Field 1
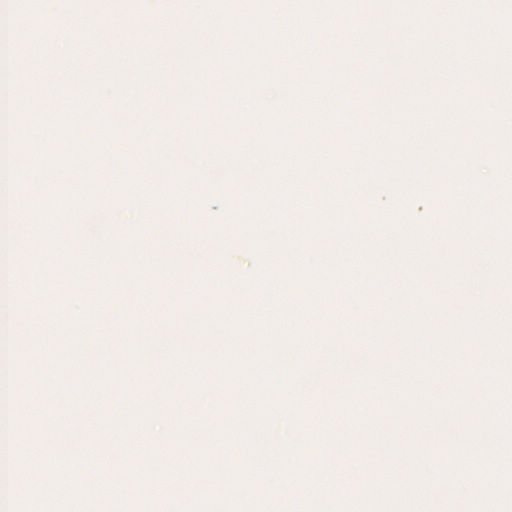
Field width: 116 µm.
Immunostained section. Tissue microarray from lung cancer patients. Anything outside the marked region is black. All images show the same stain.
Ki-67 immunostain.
Labeled "background".
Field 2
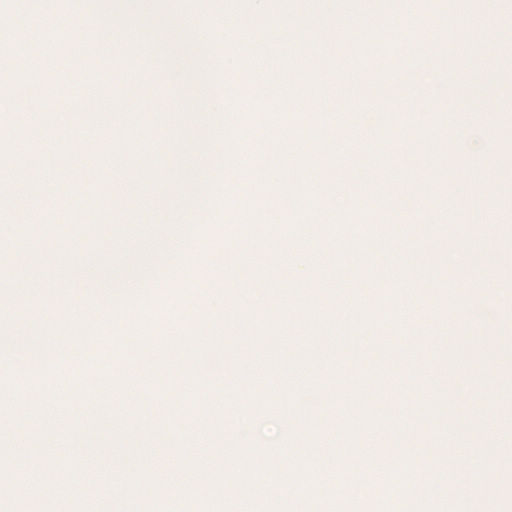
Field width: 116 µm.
Tissue type: background.
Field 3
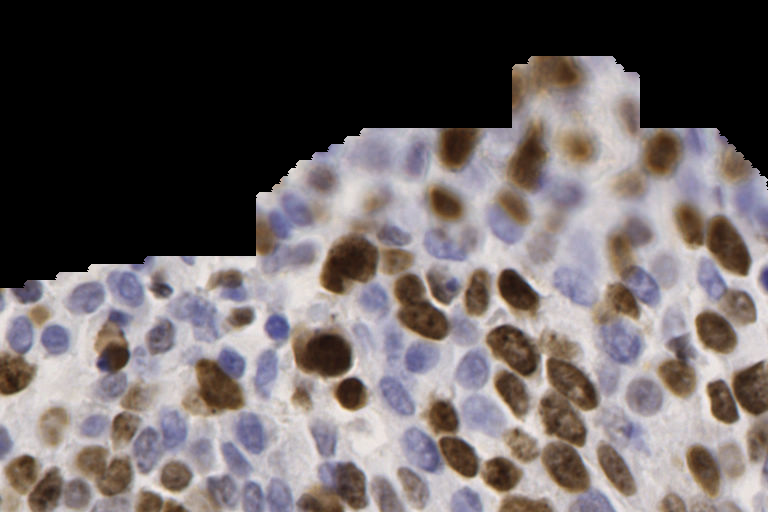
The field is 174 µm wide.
The region was marked as tumor tissue.